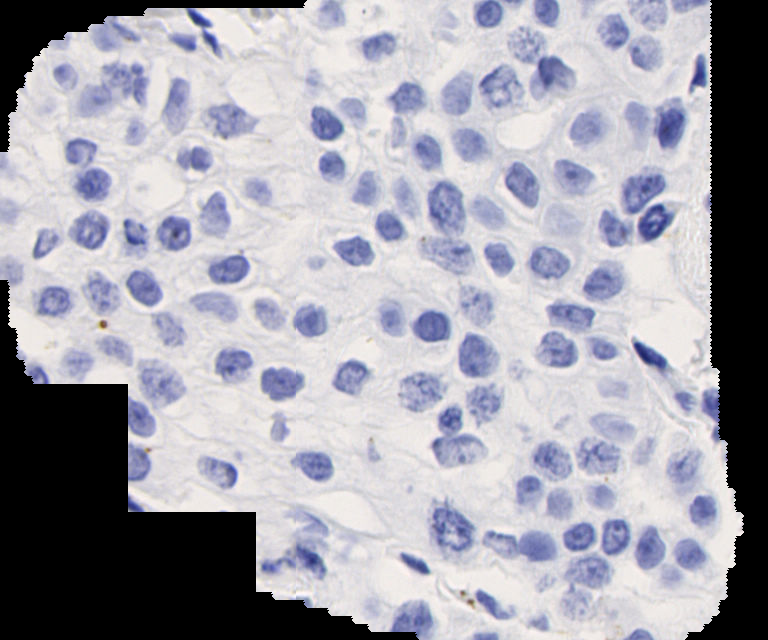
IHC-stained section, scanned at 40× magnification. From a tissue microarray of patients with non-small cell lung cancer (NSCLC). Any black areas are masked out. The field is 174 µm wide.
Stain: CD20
Tissue: tumor